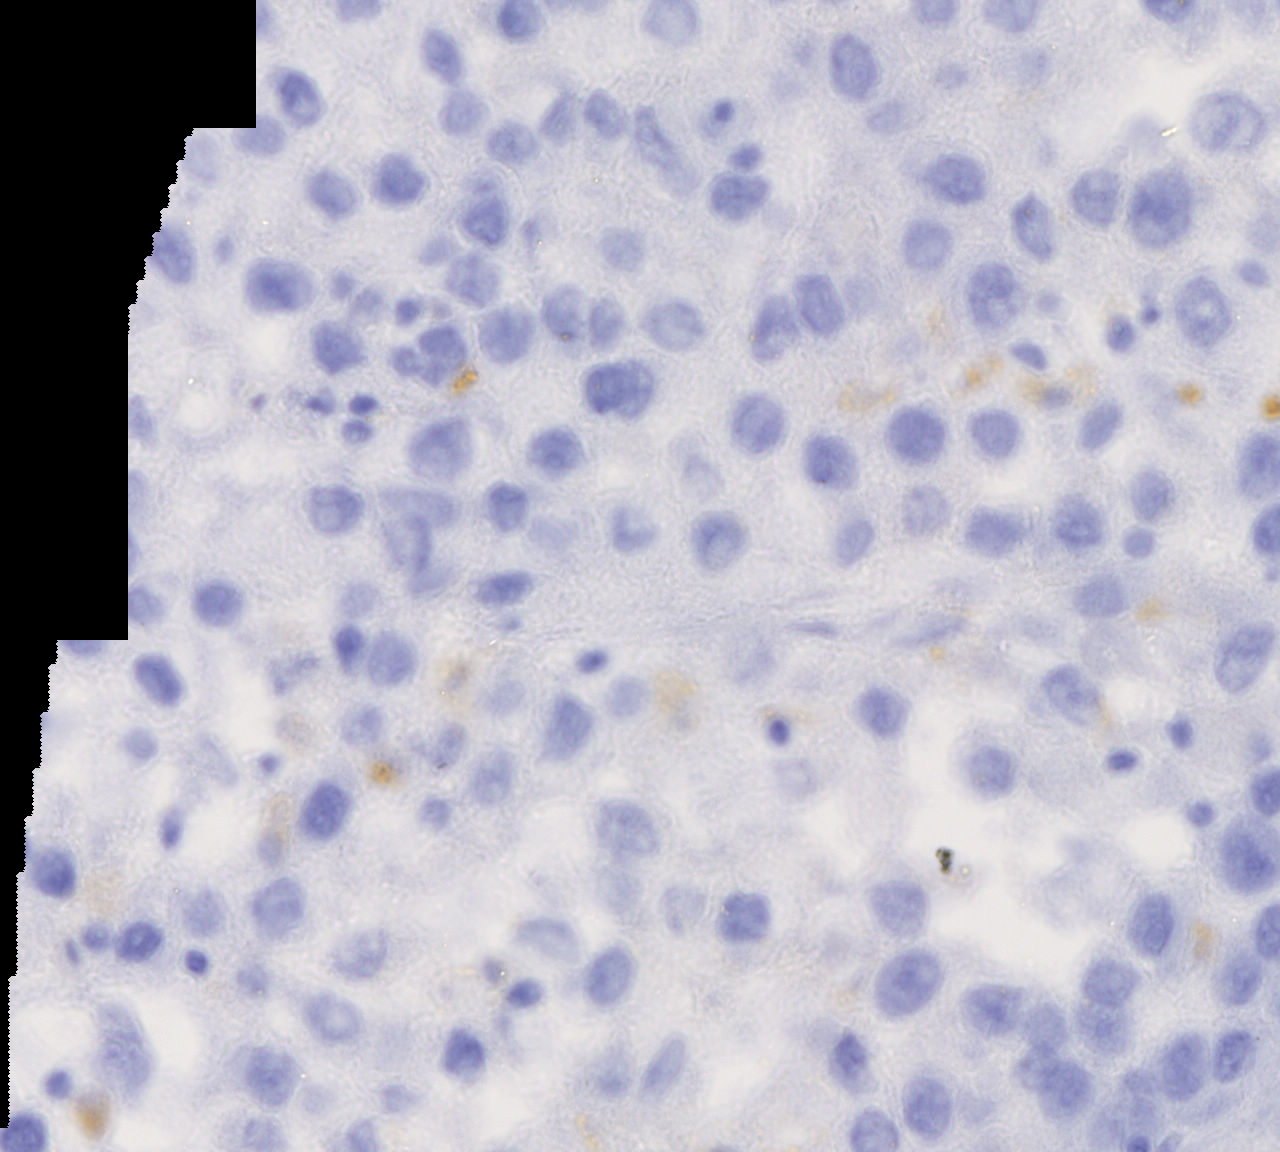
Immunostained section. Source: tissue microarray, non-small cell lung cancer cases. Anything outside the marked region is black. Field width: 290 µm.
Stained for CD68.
Predominantly tumor cells.